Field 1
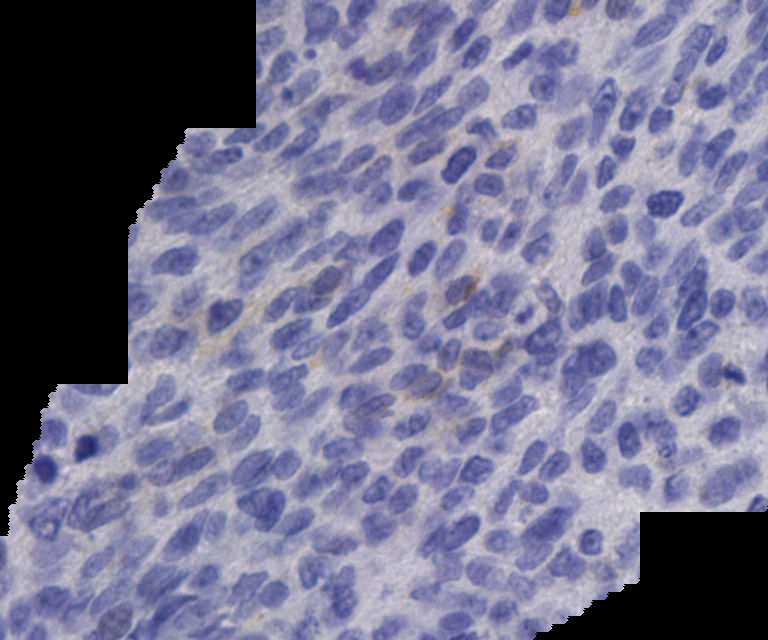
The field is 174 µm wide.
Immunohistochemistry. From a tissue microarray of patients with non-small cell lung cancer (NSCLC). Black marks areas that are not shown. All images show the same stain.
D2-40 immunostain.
Predominantly tumor tissue.
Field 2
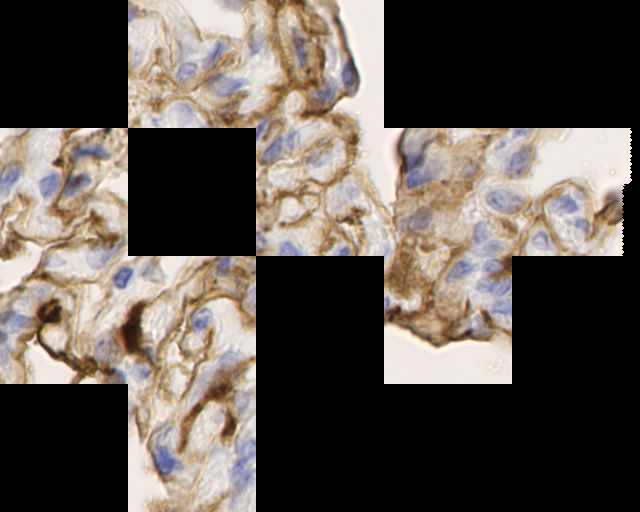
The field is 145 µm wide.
The field consists mainly of alveolar tissue.
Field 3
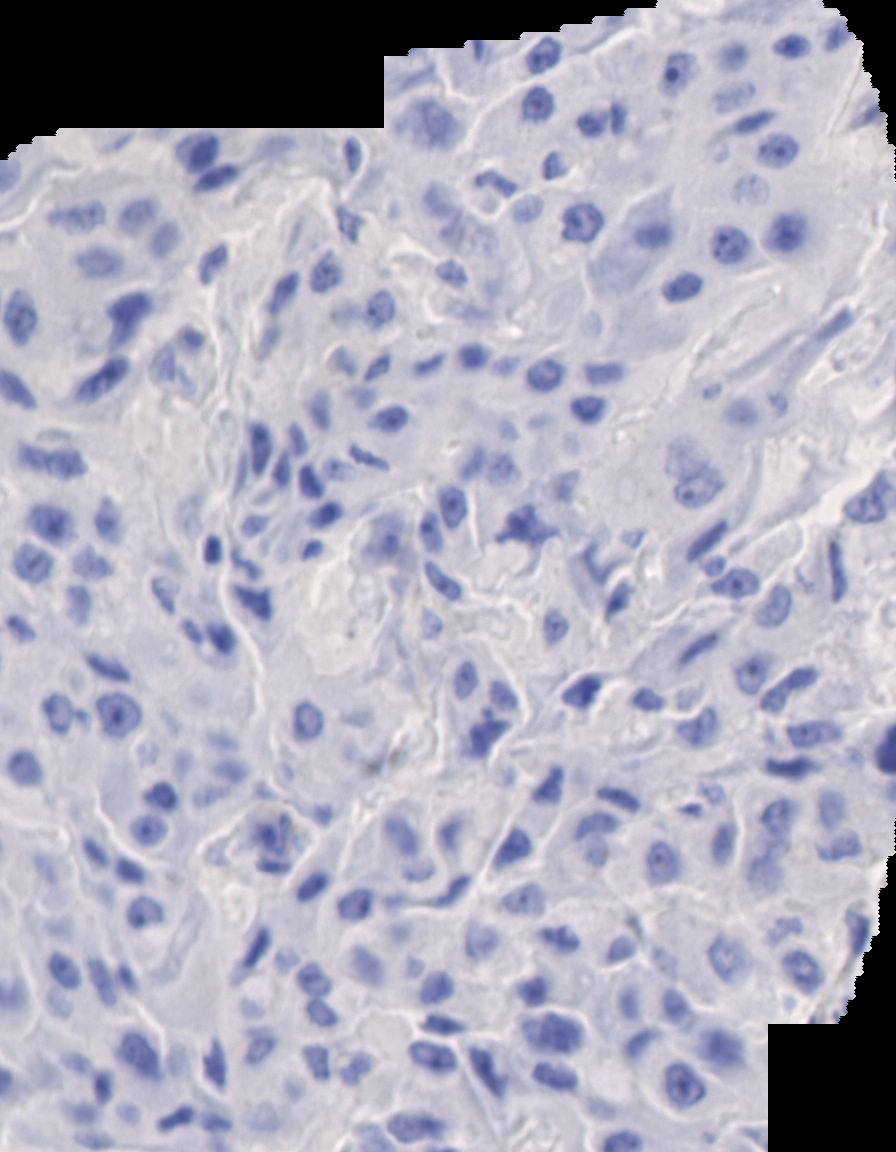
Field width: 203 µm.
Tissue type: tumor tissue.